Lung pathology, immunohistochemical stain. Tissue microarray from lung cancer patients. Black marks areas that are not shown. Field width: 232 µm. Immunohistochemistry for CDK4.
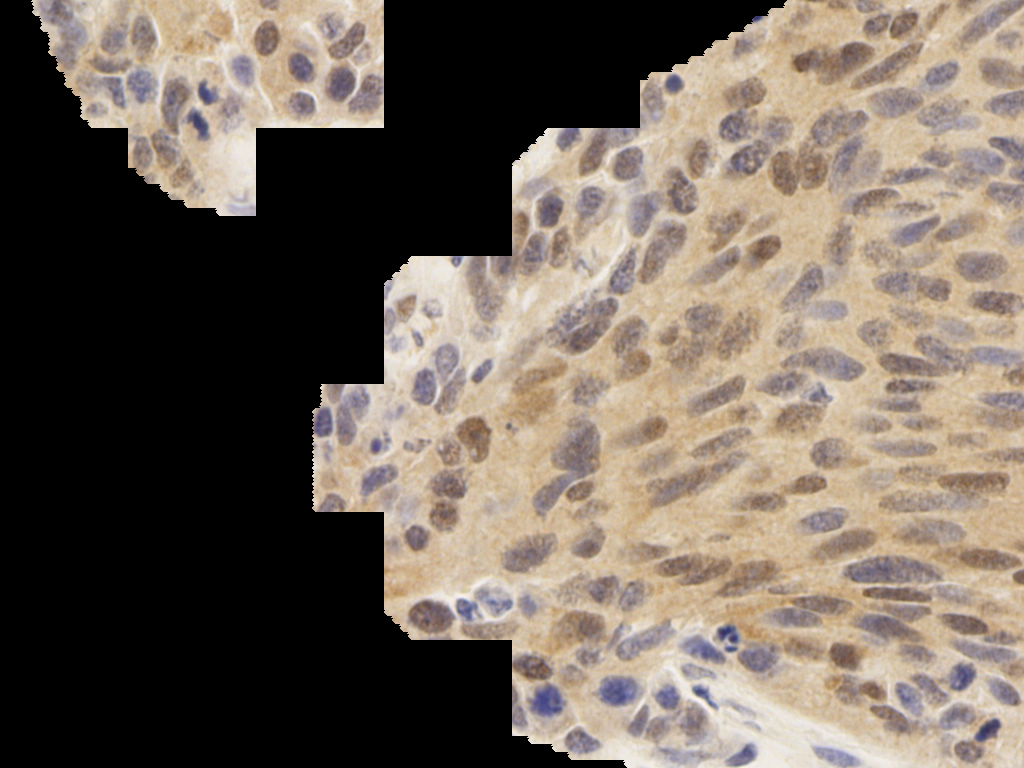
This field shows tumor cells.